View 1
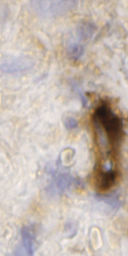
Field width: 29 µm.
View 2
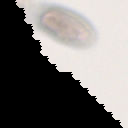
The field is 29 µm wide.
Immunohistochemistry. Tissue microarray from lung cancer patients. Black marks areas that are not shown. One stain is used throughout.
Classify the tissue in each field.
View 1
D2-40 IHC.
Alveolar tissue.
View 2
Alveolar tissue.